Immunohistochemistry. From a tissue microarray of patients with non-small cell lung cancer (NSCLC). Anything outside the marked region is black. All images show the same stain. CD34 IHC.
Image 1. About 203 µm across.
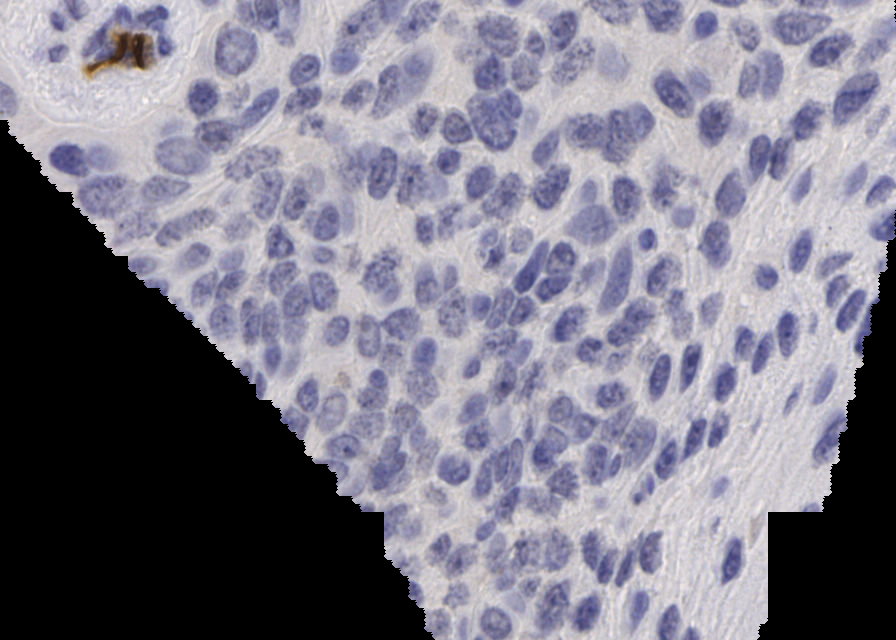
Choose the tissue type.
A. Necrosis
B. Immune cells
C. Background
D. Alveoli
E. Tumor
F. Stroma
E. Tumor
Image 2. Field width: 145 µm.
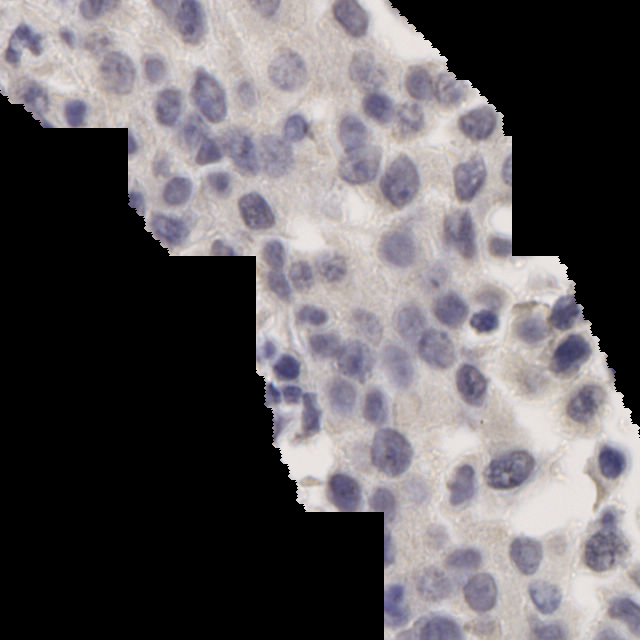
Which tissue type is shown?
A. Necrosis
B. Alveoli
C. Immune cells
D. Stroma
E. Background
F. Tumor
F. Tumor